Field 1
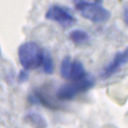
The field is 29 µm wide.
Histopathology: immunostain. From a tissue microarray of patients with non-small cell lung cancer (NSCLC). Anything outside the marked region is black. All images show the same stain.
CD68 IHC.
The field consists mainly of alveoli.
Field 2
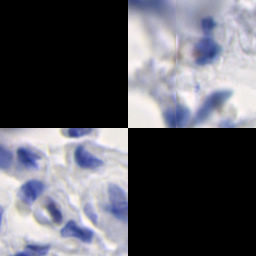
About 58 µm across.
Predominantly alveoli.